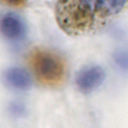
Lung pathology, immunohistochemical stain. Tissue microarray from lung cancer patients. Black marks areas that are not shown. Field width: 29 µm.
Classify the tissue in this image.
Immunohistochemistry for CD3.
Alveolar tissue.